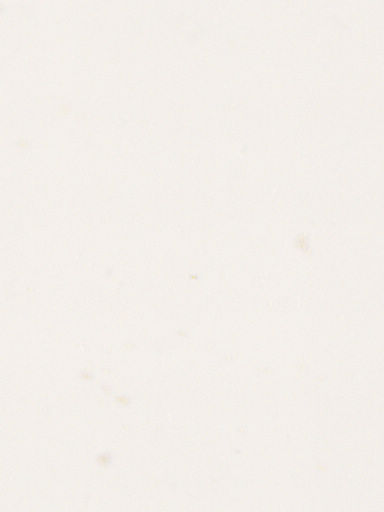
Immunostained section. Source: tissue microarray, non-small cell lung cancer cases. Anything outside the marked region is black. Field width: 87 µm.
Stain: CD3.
Tissue type: background.